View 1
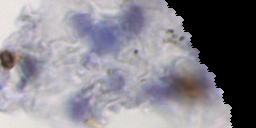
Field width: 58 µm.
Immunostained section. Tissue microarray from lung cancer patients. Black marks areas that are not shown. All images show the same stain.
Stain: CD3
Tissue: alveoli
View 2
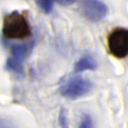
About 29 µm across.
Tissue: alveoli
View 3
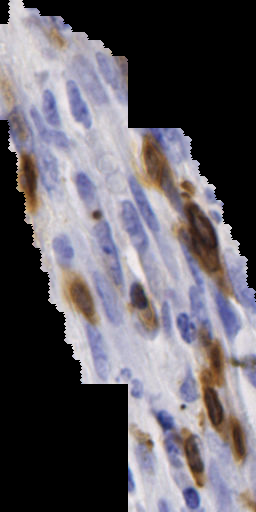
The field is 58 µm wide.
Tissue: stroma